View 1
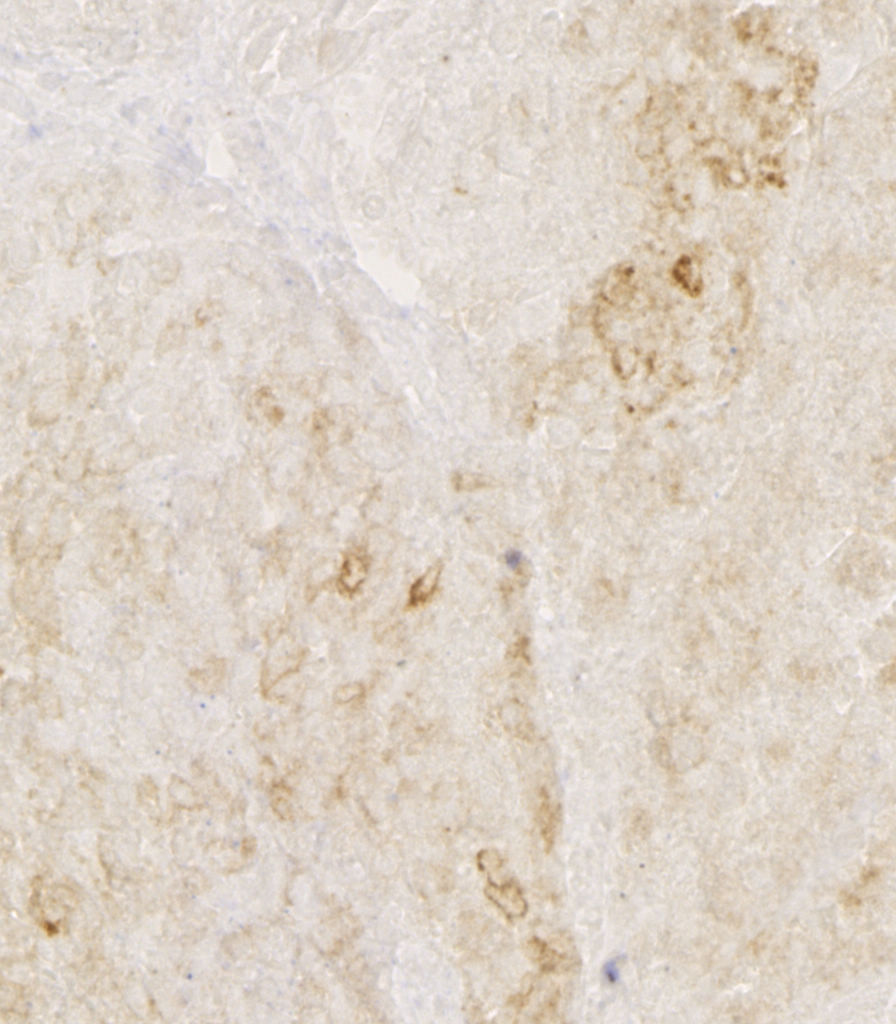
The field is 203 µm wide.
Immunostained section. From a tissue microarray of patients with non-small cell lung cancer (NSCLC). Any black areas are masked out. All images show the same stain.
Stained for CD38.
{"tissue": "necrosis"}
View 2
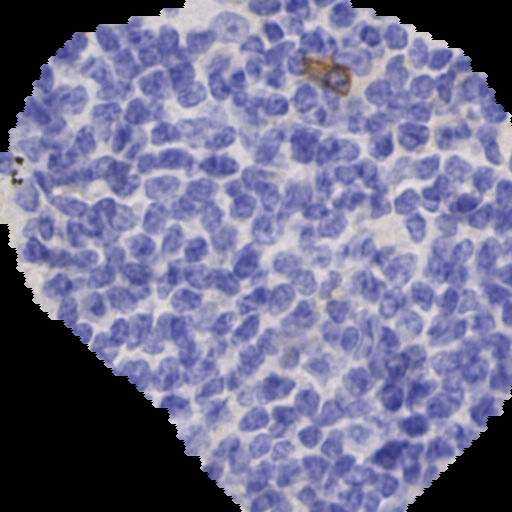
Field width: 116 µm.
{"tissue": "immune cells"}